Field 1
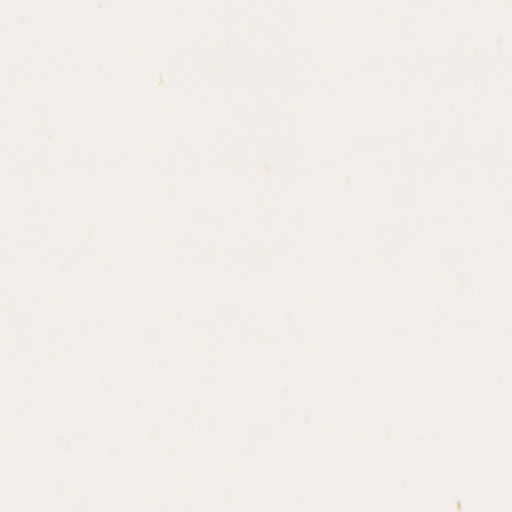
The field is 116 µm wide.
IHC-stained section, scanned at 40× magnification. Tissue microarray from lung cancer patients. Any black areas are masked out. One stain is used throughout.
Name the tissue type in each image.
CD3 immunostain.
Background.
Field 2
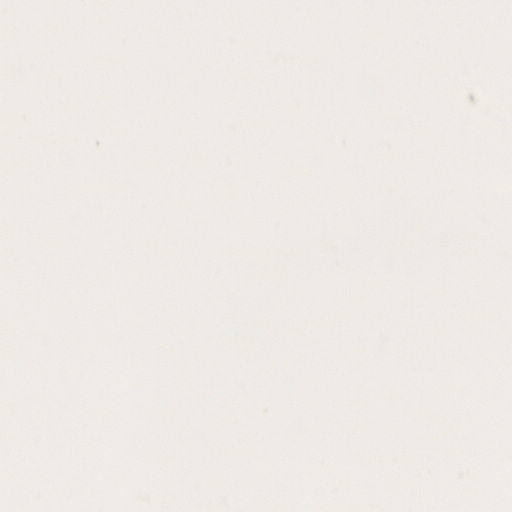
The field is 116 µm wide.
Background.